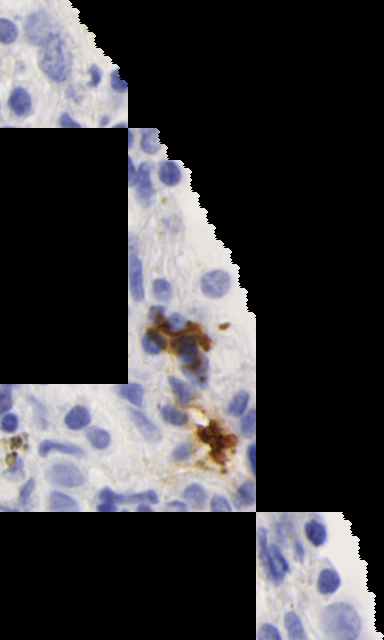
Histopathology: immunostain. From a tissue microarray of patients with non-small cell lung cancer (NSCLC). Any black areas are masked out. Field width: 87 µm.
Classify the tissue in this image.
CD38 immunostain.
Alveoli.